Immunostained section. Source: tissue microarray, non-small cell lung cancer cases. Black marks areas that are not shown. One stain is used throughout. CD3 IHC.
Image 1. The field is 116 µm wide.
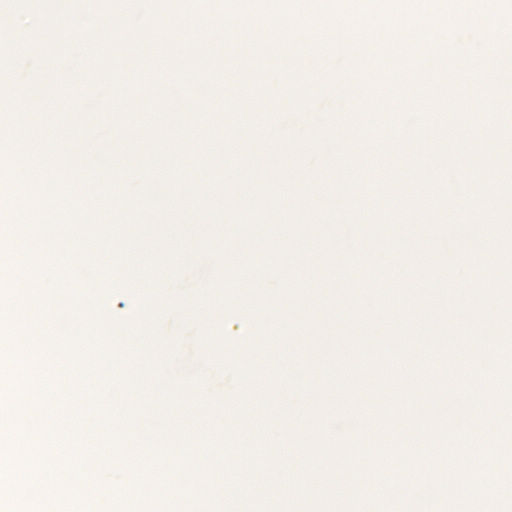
Tissue: background
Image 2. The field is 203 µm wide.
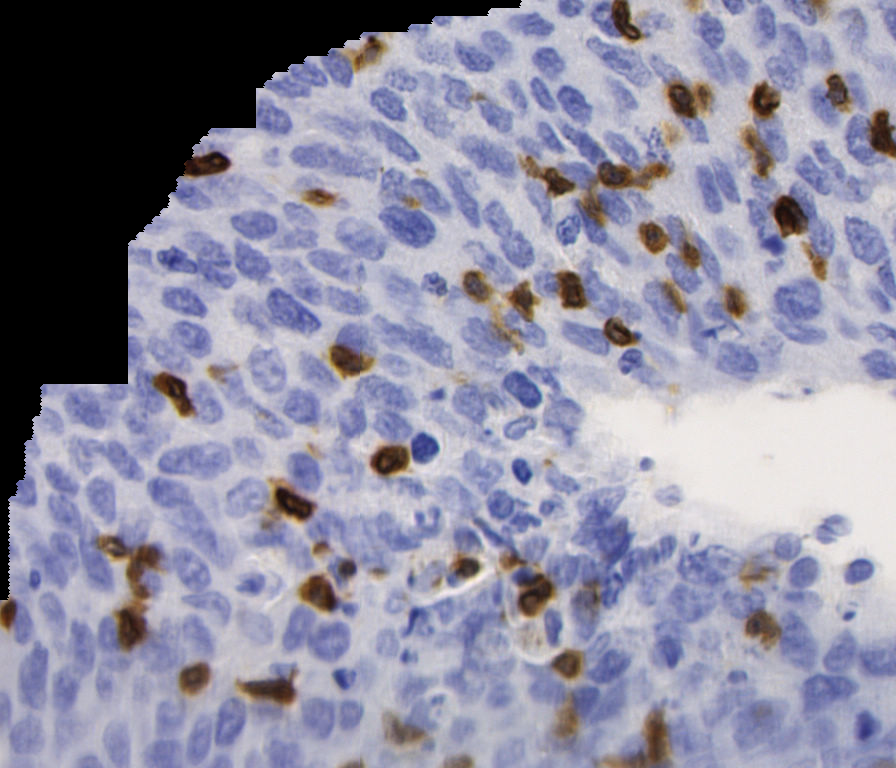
Tissue: tumor